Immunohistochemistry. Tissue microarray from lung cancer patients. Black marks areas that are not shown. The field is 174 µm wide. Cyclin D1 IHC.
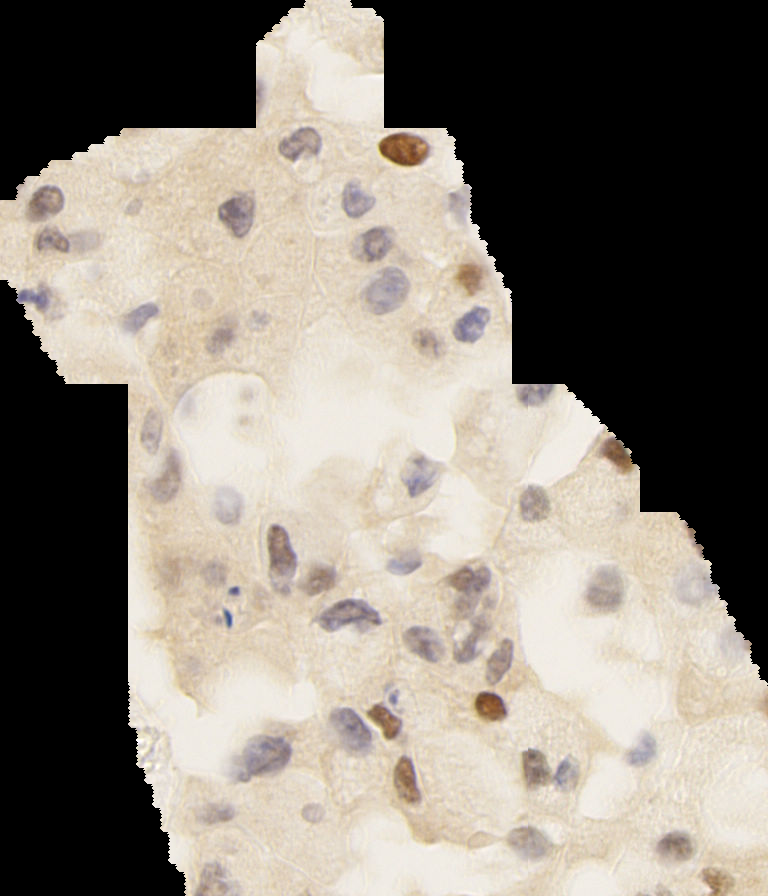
Tissue: tumor